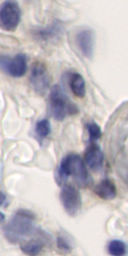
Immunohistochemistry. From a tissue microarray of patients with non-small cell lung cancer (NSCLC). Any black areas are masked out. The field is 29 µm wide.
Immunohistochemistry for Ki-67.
The region was marked as alveolar tissue.